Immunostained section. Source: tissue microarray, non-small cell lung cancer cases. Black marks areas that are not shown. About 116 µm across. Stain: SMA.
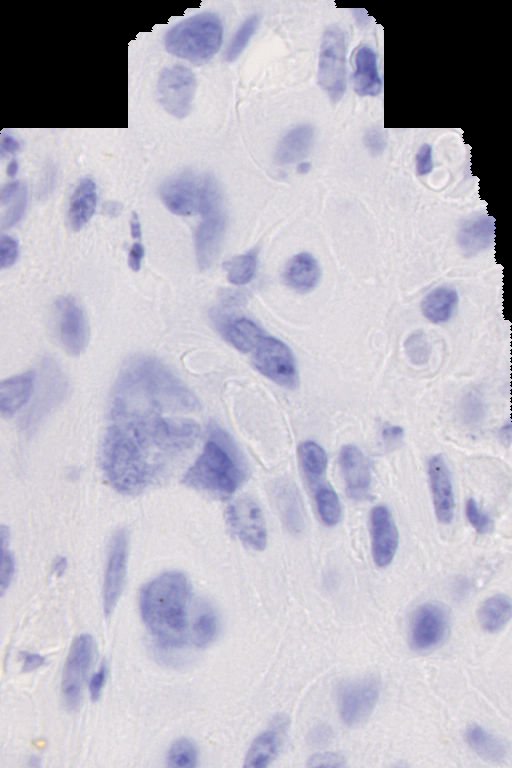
Tissue: tumor